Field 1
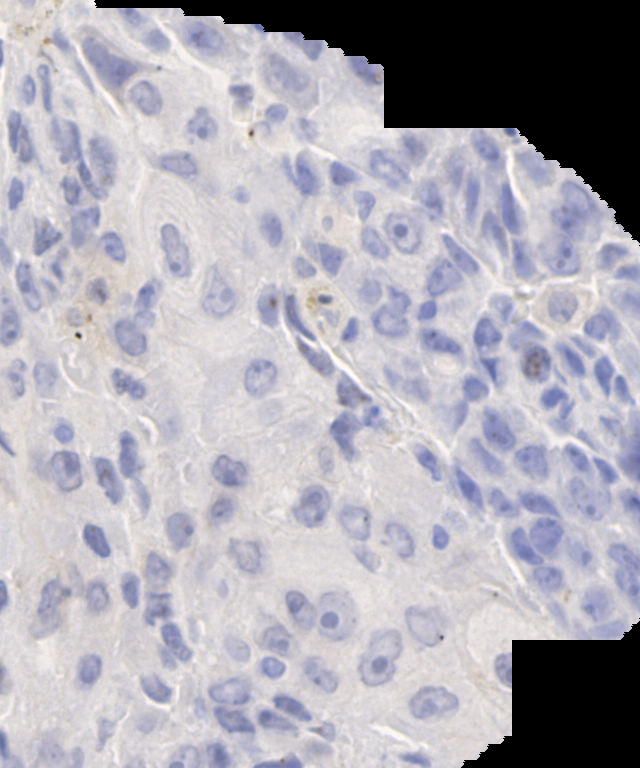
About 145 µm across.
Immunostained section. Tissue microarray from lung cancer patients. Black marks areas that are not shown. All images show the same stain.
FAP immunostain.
Predominantly tumor.
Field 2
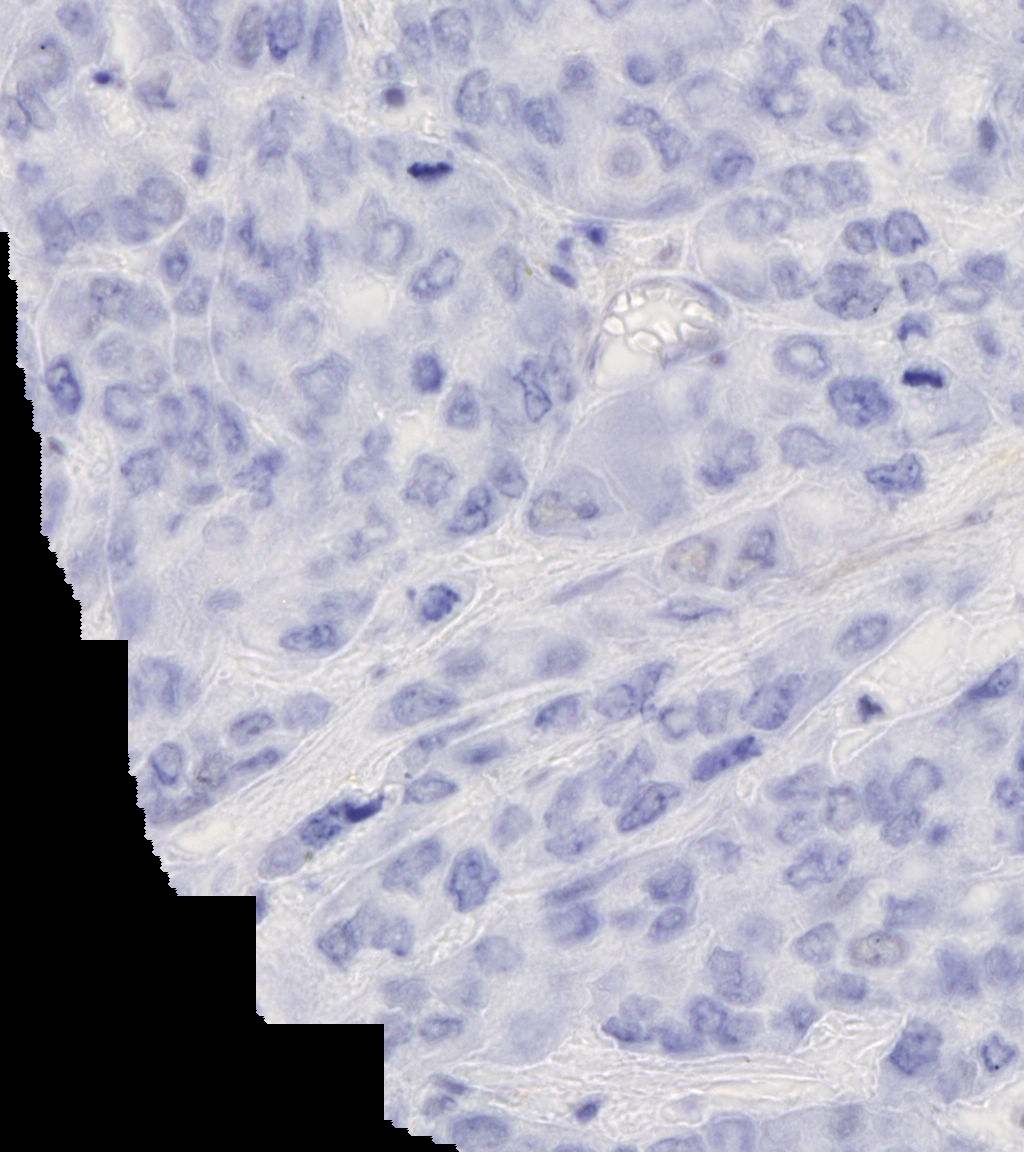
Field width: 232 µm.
Tumor.
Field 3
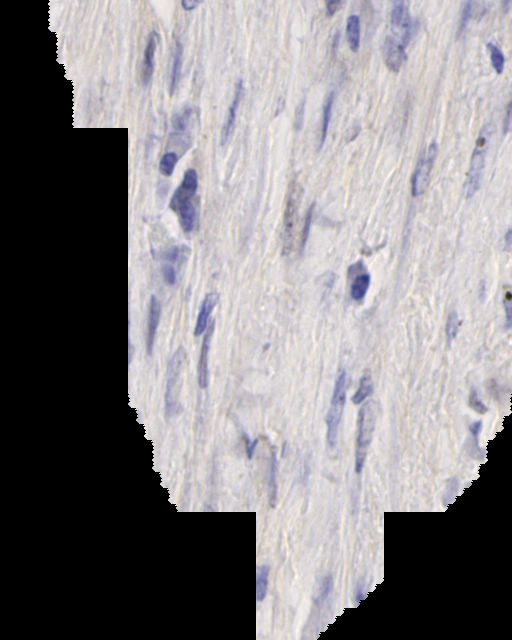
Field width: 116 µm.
The field consists mainly of stromal tissue.
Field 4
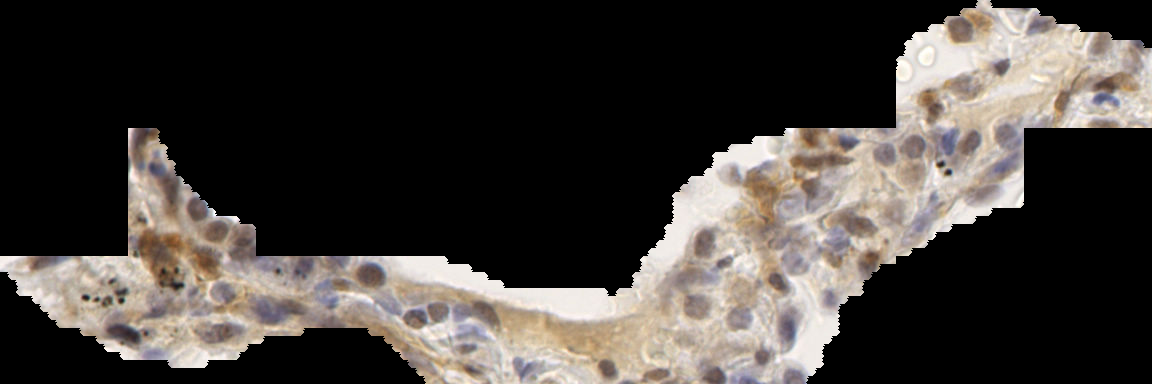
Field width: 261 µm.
Alveolar tissue.